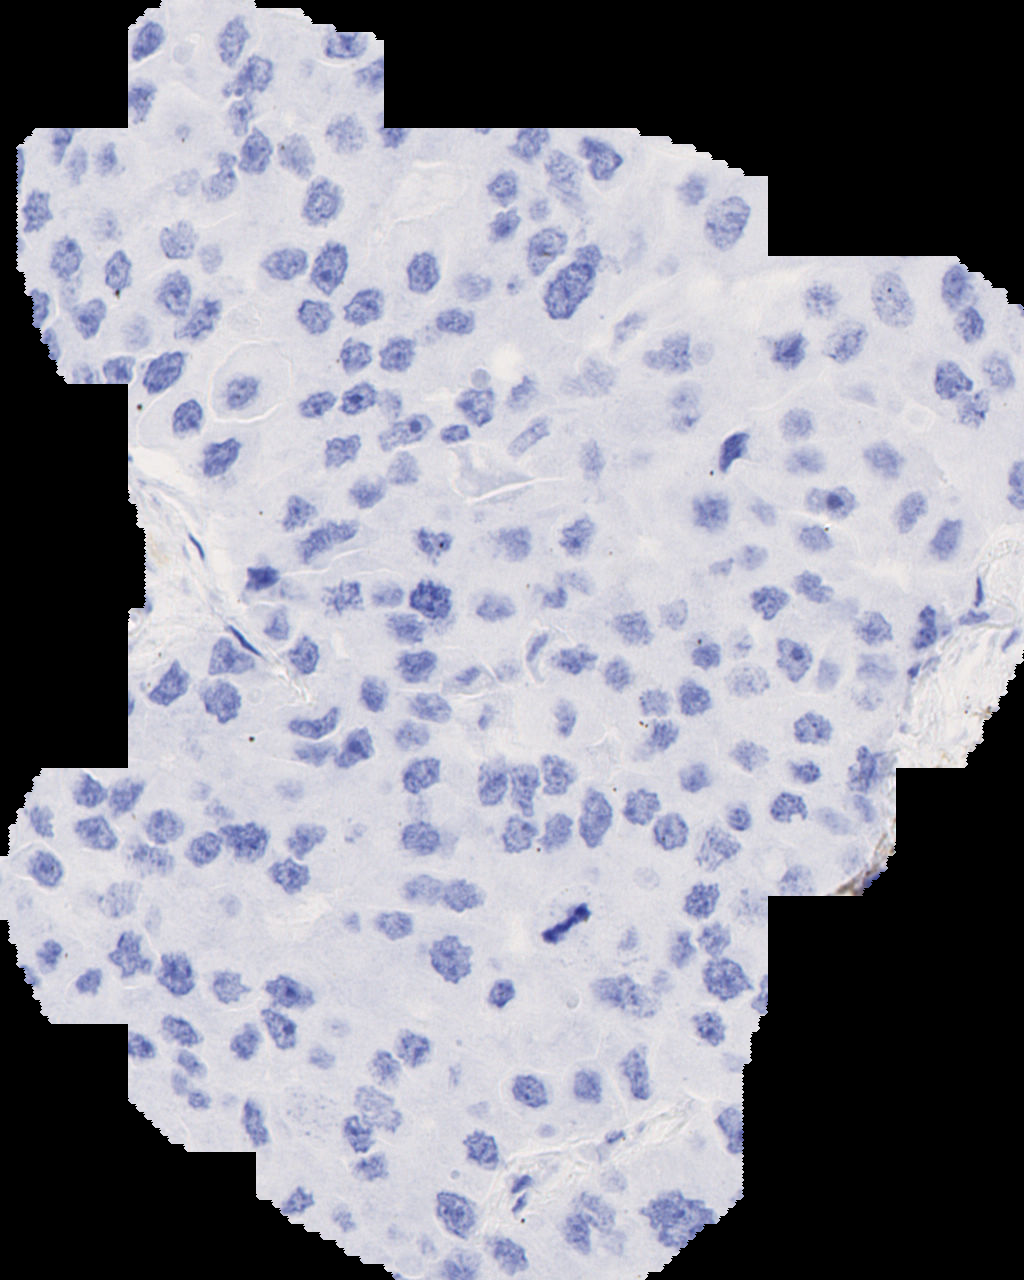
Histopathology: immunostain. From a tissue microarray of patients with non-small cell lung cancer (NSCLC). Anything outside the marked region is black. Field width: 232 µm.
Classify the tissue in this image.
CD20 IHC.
Tumor.